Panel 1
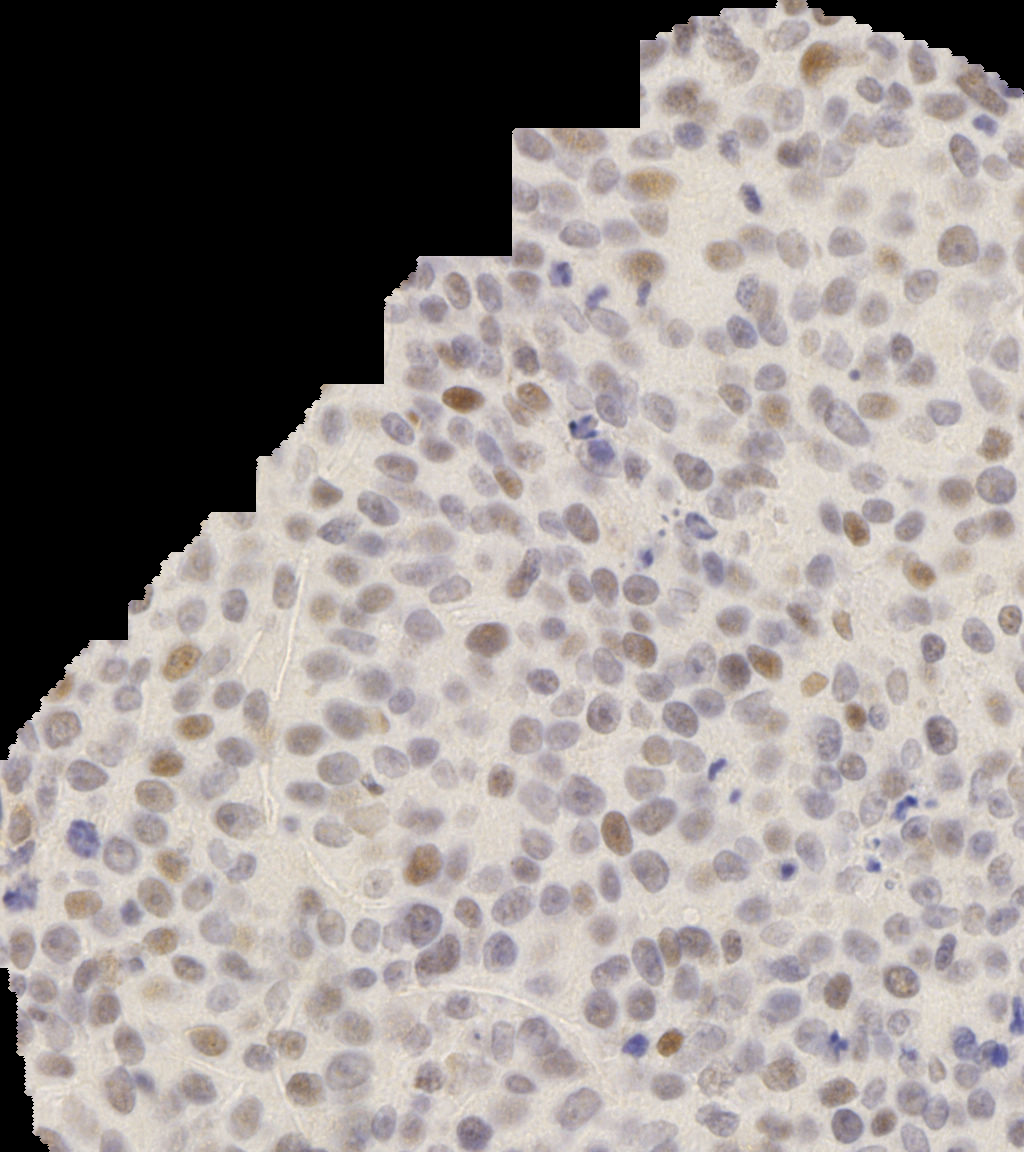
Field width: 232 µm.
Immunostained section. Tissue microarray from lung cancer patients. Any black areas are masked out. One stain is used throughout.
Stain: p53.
The field consists mainly of tumor tissue.
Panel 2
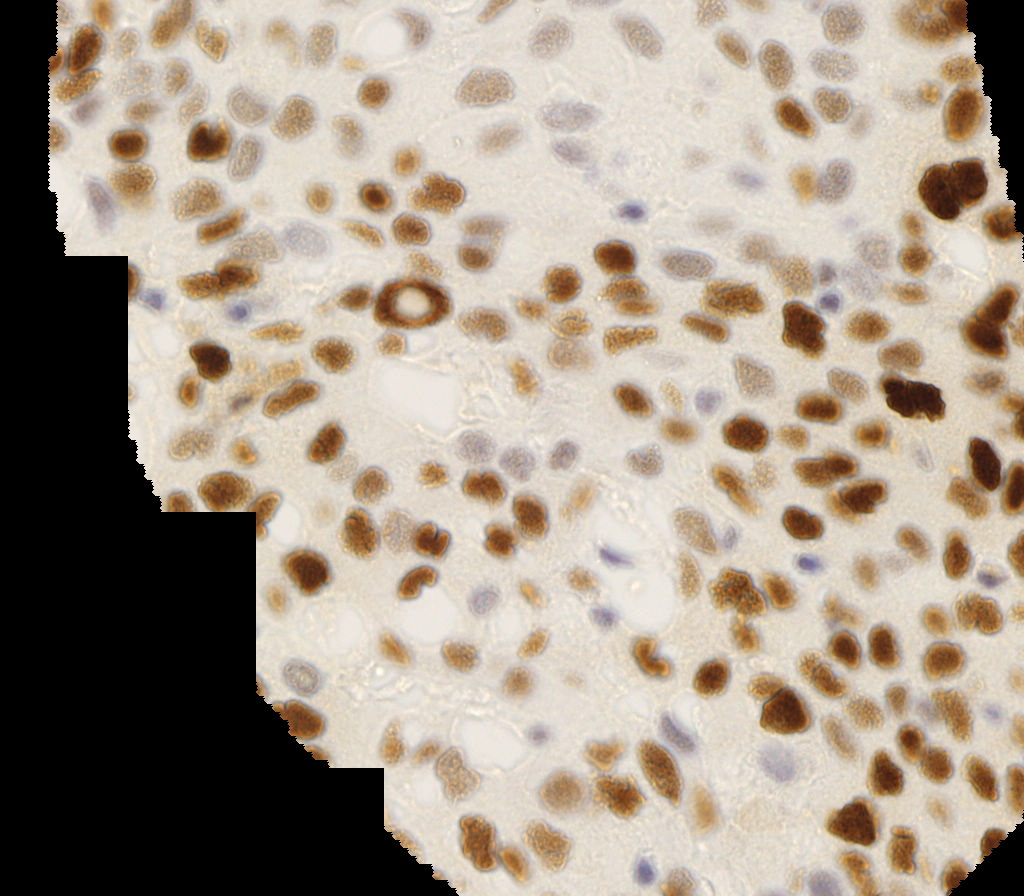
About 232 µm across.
Predominantly tumor tissue.
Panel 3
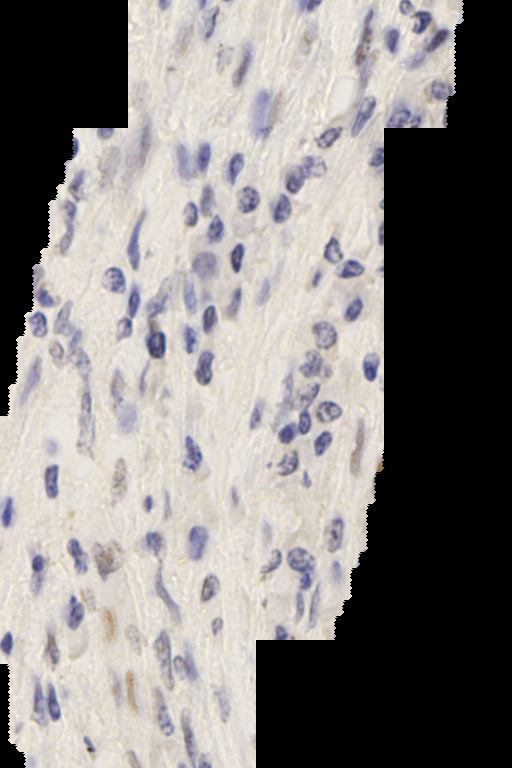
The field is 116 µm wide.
Stromal tissue.